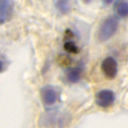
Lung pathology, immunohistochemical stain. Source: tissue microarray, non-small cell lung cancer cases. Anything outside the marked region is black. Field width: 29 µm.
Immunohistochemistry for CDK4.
Predominantly alveolar tissue.